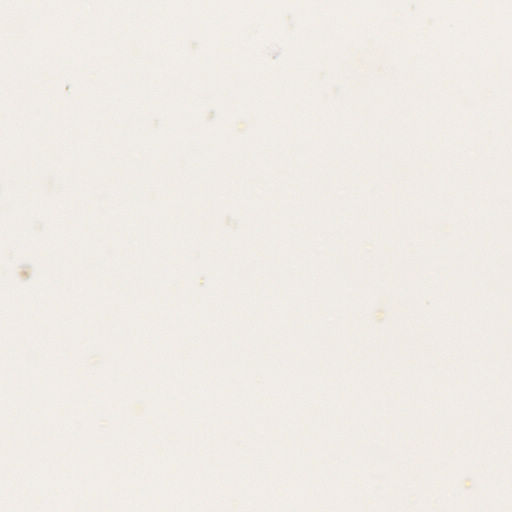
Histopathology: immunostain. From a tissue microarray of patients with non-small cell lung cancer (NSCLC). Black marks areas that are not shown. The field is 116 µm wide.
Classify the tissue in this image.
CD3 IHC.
Background.